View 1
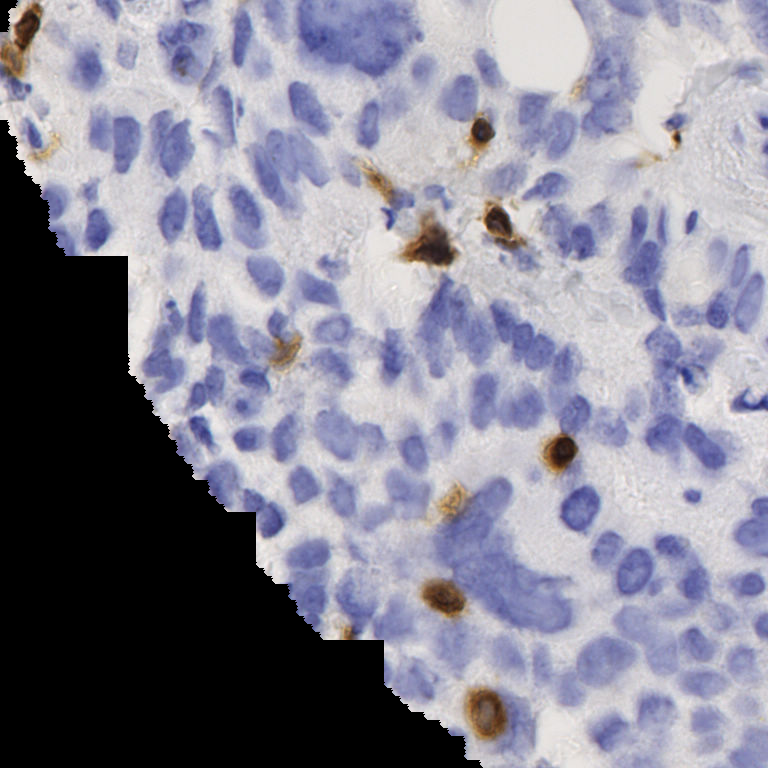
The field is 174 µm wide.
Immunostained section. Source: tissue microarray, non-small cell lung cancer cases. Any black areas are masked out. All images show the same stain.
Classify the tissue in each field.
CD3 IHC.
Tumor cells.
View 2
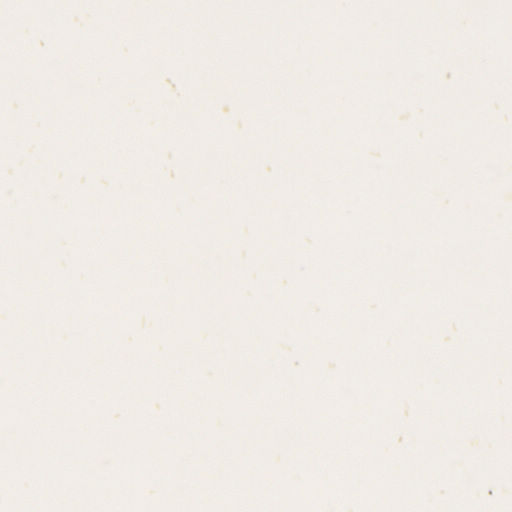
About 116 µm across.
Background.
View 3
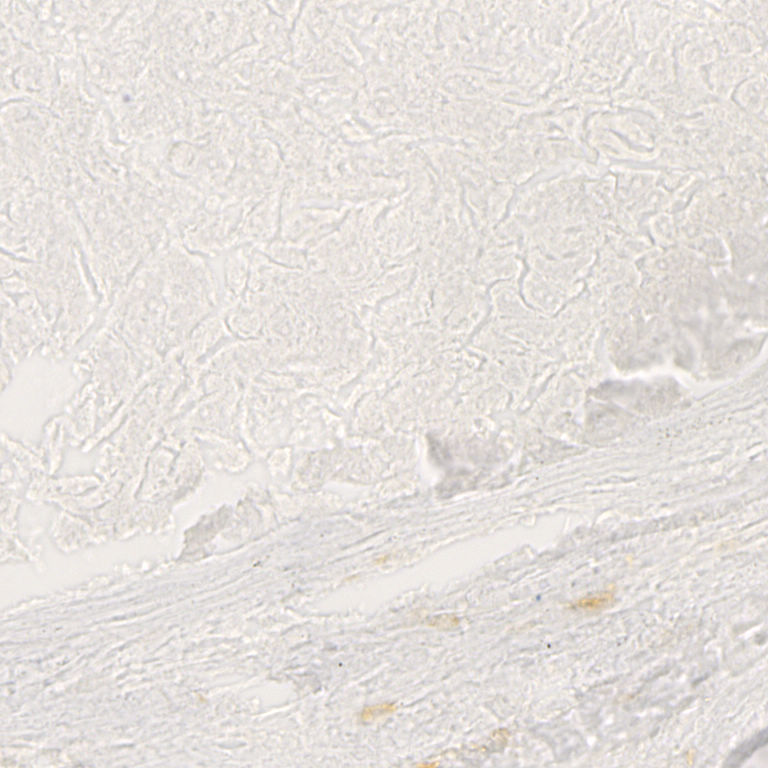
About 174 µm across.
Necrosis.